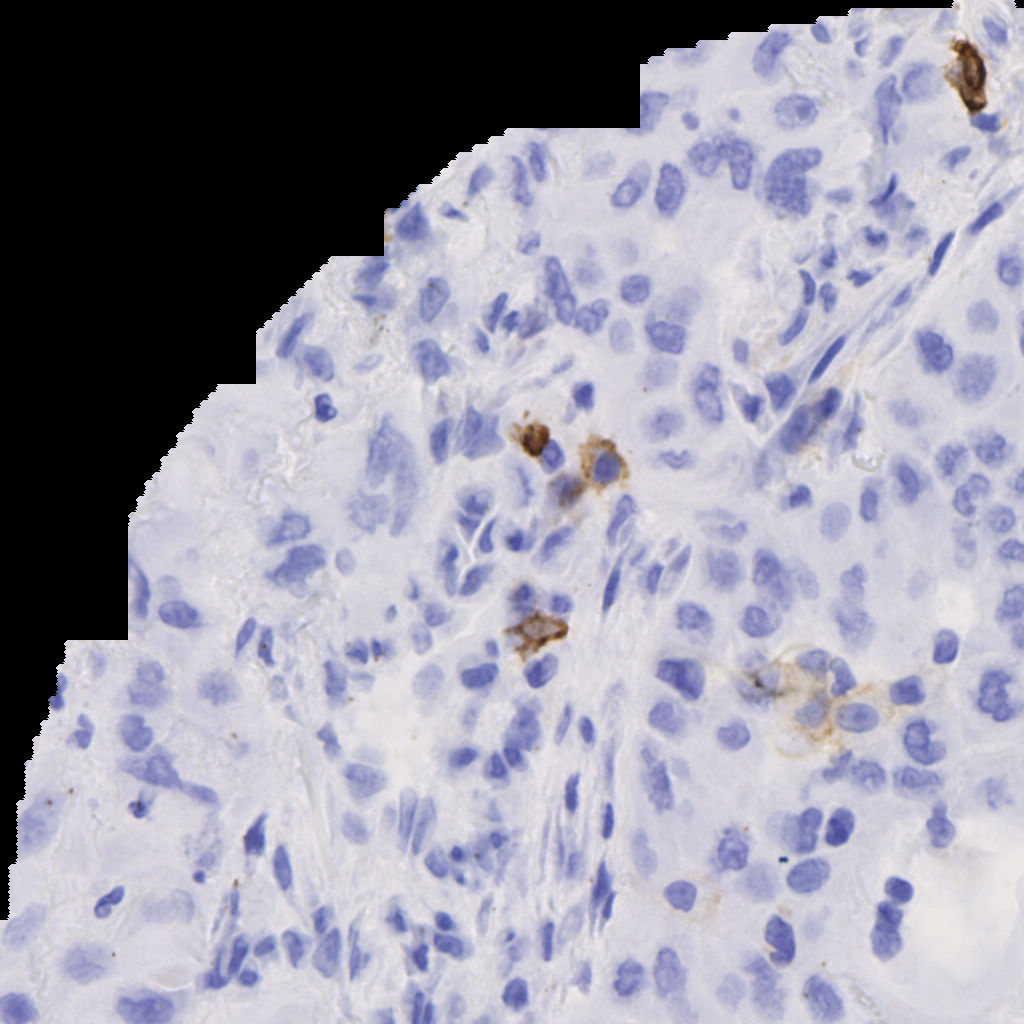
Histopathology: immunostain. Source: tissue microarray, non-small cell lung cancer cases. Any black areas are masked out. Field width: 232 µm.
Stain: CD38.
The region was marked as tumor.